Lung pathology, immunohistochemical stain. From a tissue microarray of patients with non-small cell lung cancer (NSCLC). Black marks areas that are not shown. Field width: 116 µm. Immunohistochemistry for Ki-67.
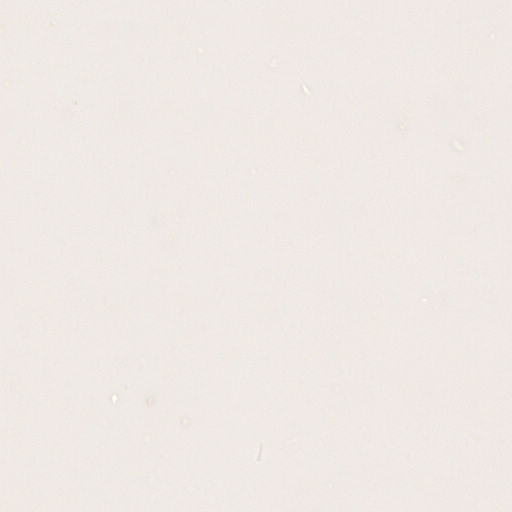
Labeled "background".